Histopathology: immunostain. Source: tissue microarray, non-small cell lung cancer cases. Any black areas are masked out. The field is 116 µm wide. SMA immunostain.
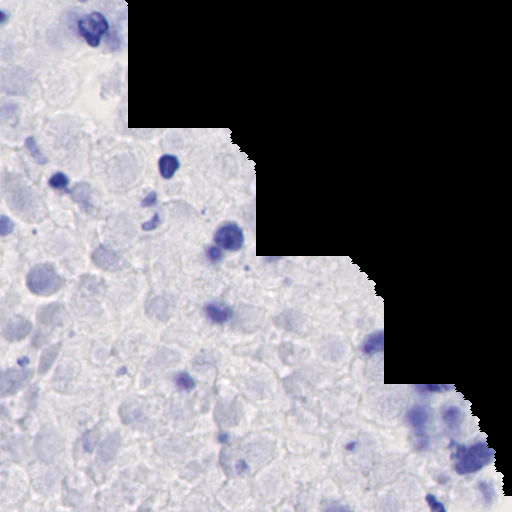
The region was marked as necrotic tissue.